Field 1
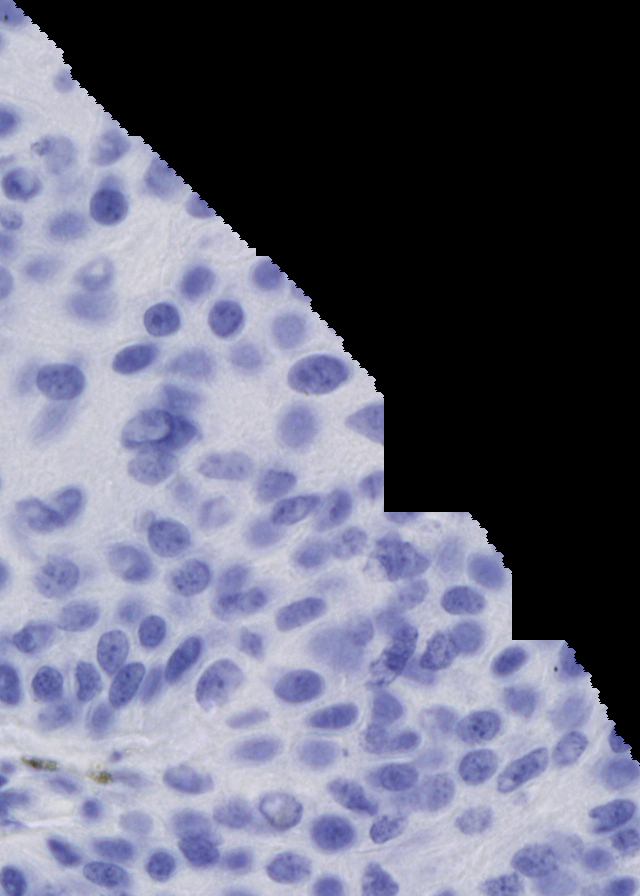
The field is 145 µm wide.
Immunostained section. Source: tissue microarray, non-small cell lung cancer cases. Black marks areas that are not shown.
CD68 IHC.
The field consists mainly of tumor tissue.
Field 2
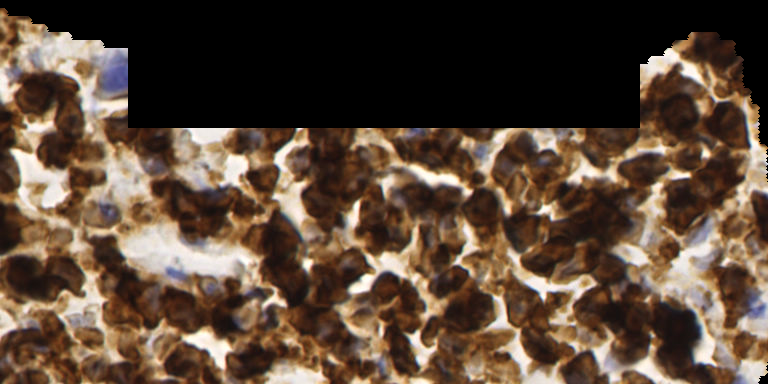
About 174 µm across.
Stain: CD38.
Tissue type: immune cells.
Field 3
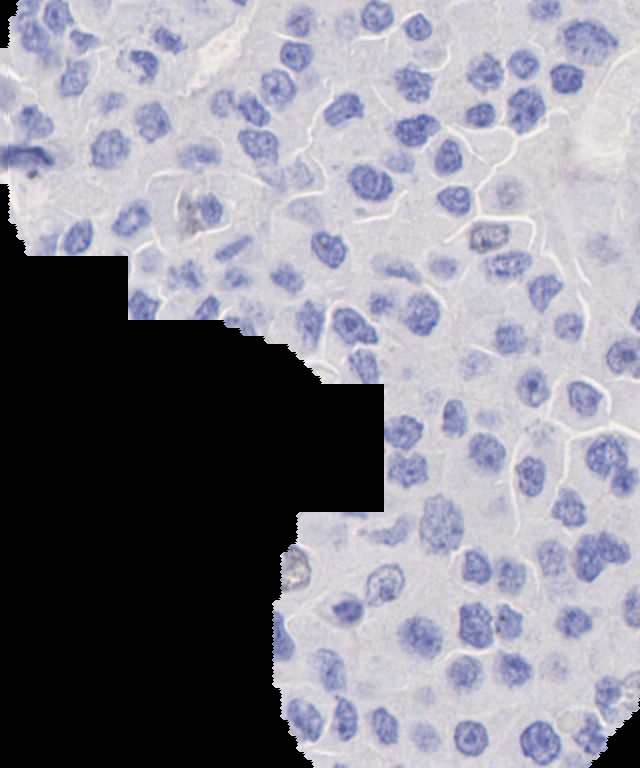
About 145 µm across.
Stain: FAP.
The field consists mainly of tumor tissue.
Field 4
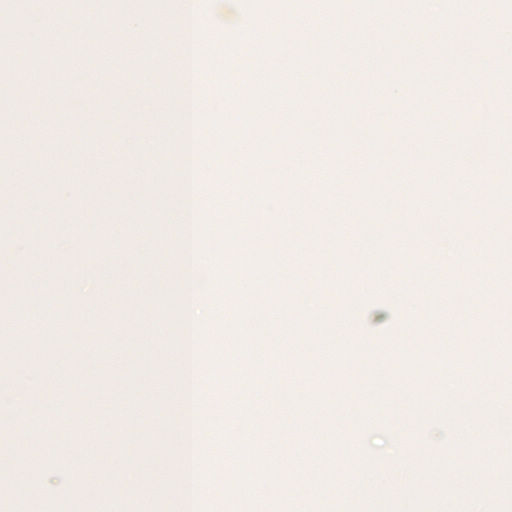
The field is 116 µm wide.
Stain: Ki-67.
Background.